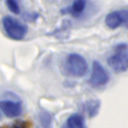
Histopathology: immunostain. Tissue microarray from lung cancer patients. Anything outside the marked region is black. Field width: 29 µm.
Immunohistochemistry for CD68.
The field consists mainly of alveoli.